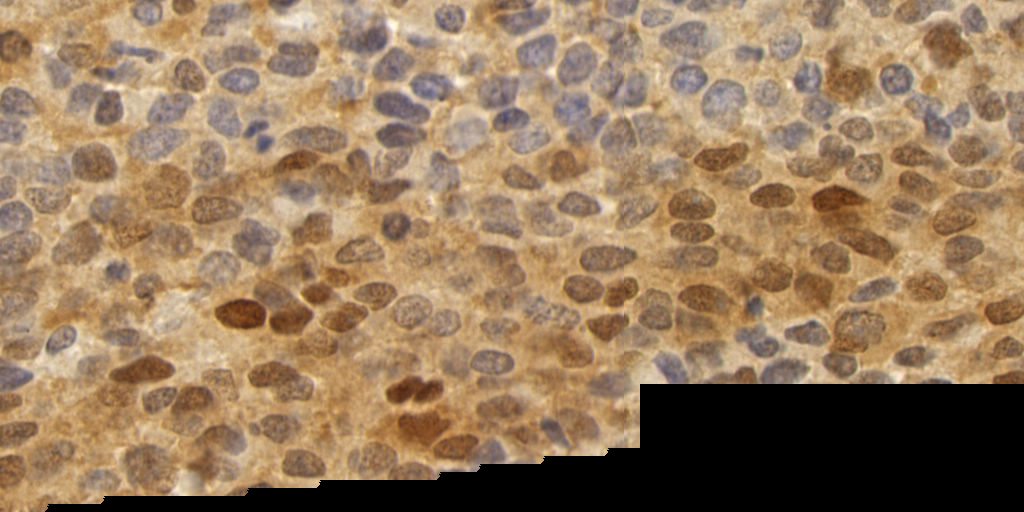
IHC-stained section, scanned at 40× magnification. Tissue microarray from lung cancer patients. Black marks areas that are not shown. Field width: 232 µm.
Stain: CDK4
Tissue: tumor